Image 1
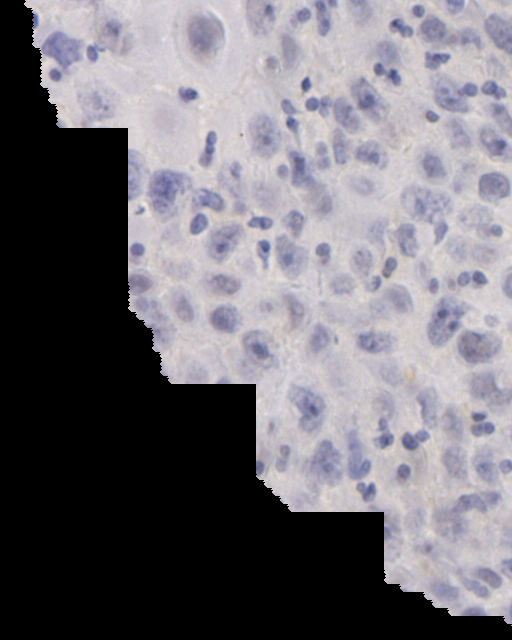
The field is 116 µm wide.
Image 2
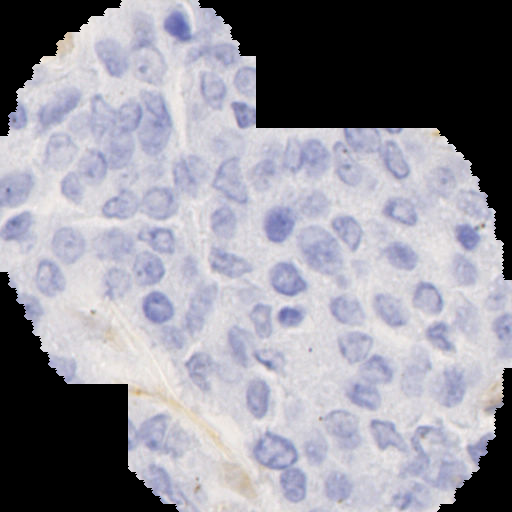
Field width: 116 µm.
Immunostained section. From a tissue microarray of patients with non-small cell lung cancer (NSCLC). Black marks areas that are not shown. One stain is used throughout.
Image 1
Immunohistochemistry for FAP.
The field consists mainly of tumor tissue.
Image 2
Predominantly tumor tissue.